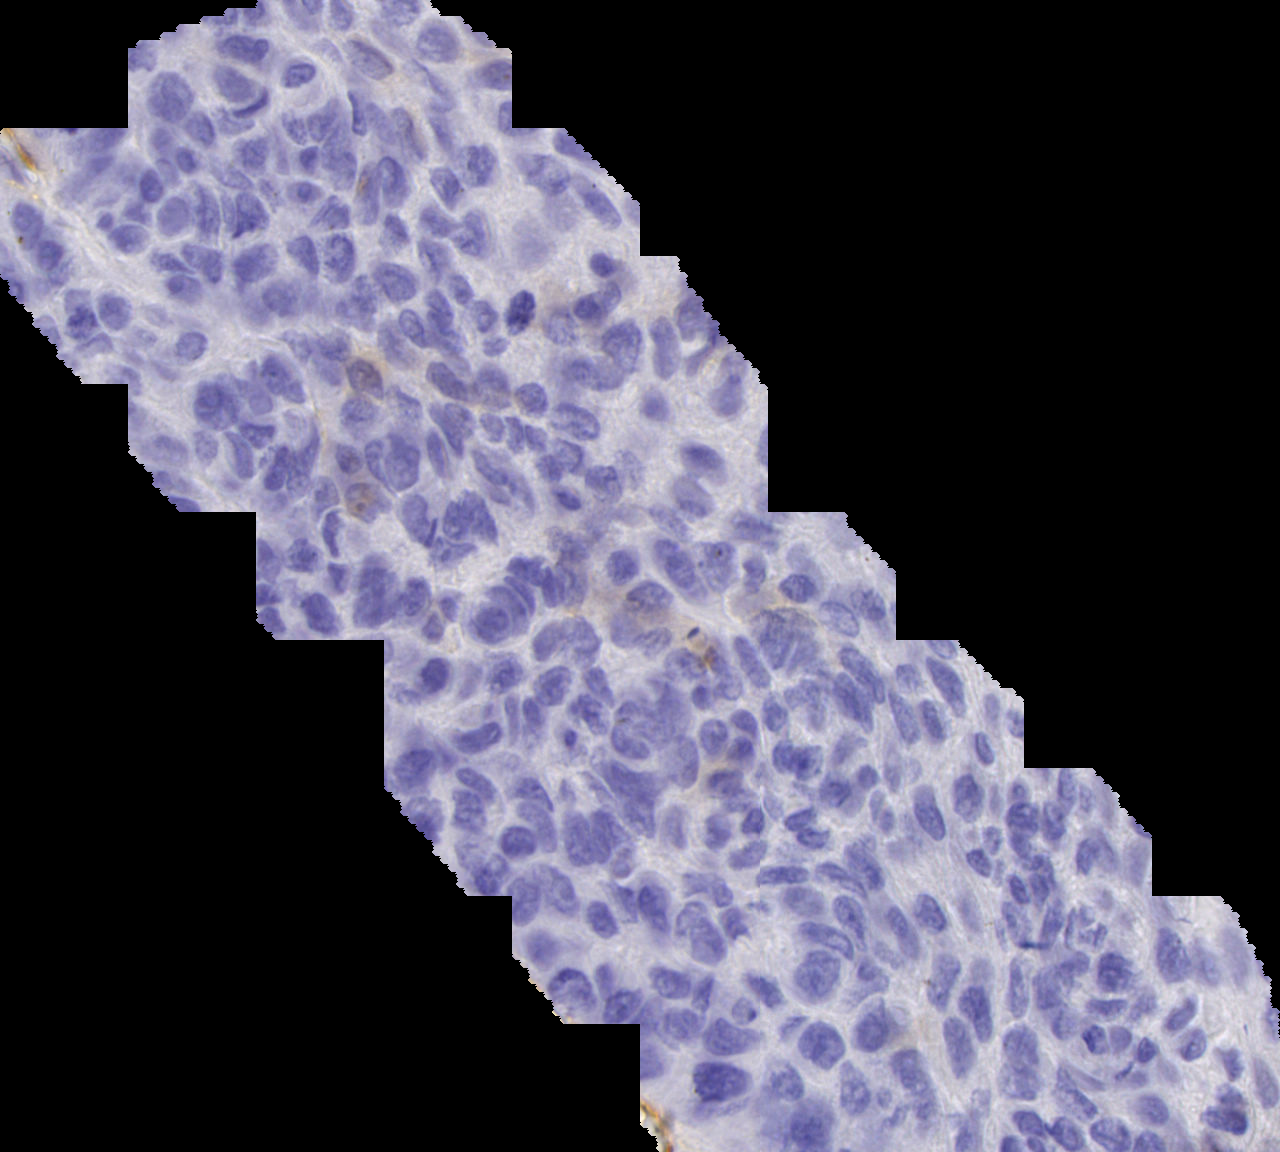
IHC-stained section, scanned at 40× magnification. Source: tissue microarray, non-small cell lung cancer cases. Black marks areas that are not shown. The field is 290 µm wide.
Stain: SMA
Tissue: tumor